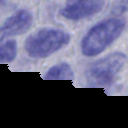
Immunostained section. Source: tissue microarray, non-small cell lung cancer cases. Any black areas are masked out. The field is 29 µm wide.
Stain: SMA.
Tumor cells.